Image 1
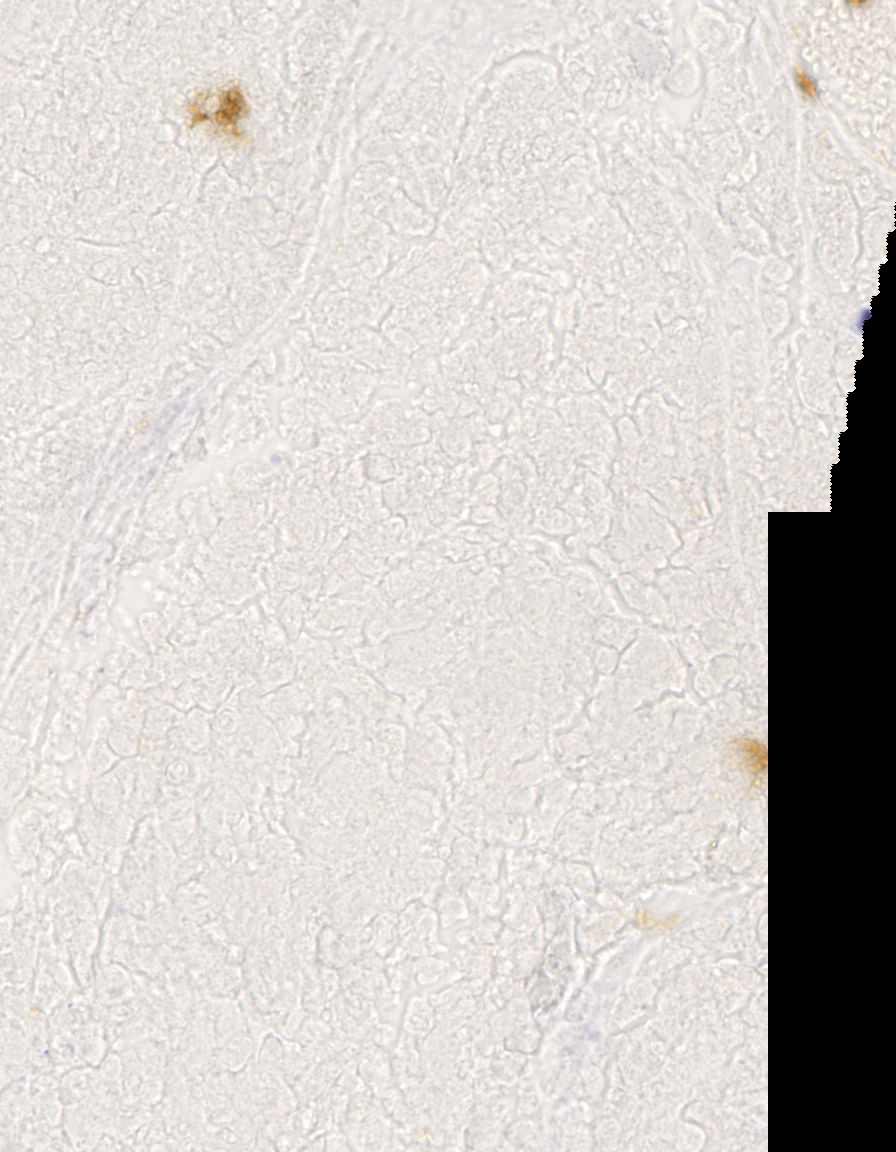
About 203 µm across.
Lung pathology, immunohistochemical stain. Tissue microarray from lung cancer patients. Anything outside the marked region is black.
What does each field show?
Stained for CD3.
Necrotic tissue.
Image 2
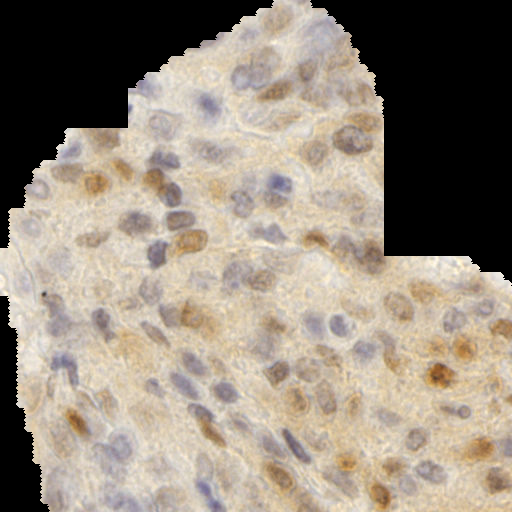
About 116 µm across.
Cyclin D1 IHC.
Tumor tissue.
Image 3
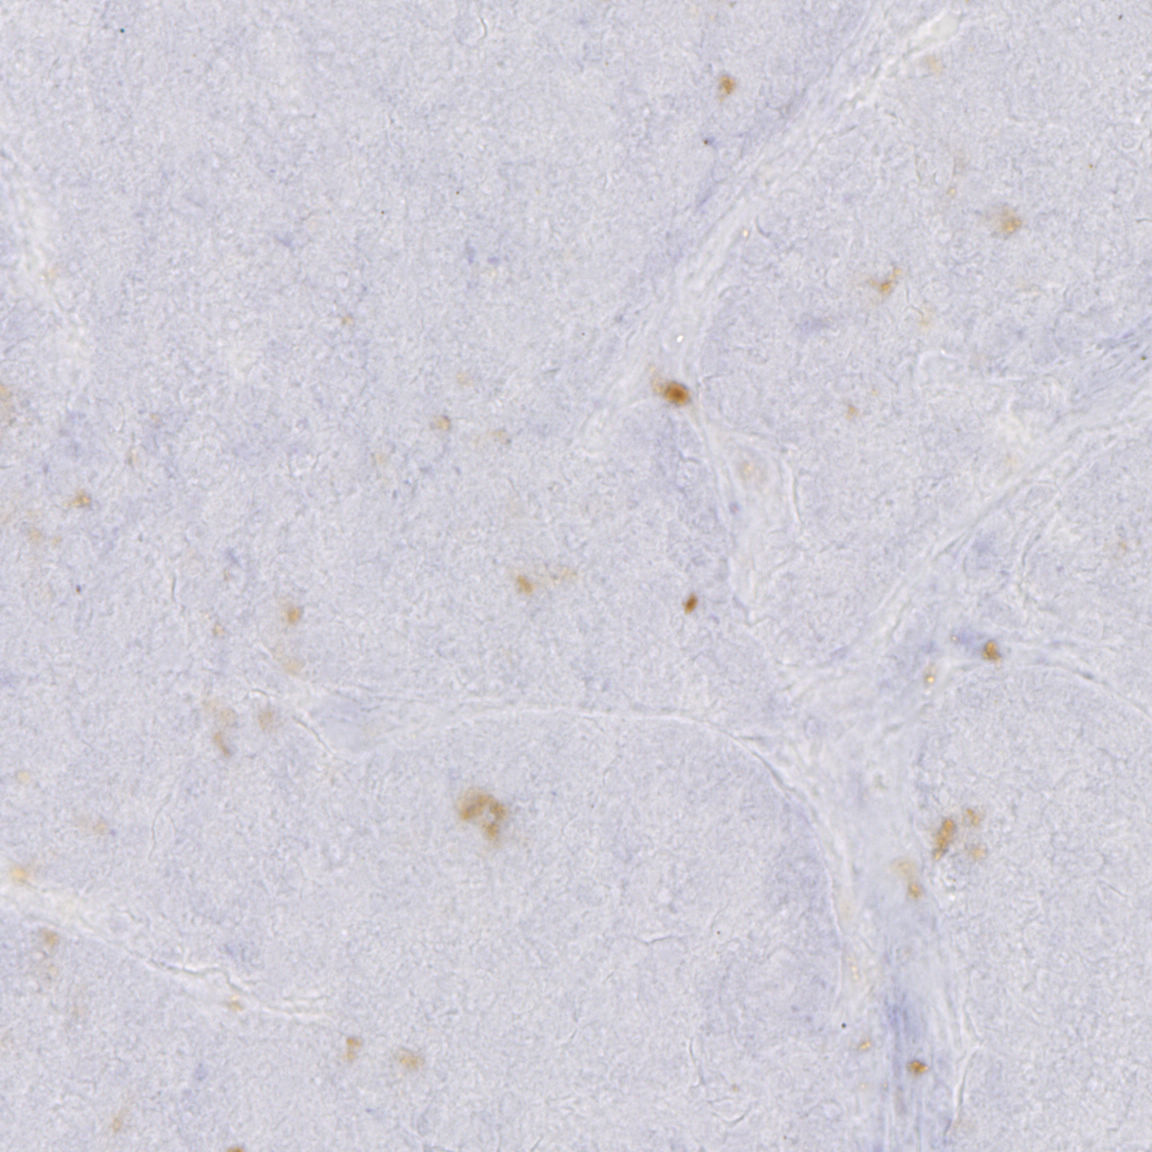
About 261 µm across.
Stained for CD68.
Necrotic tissue.